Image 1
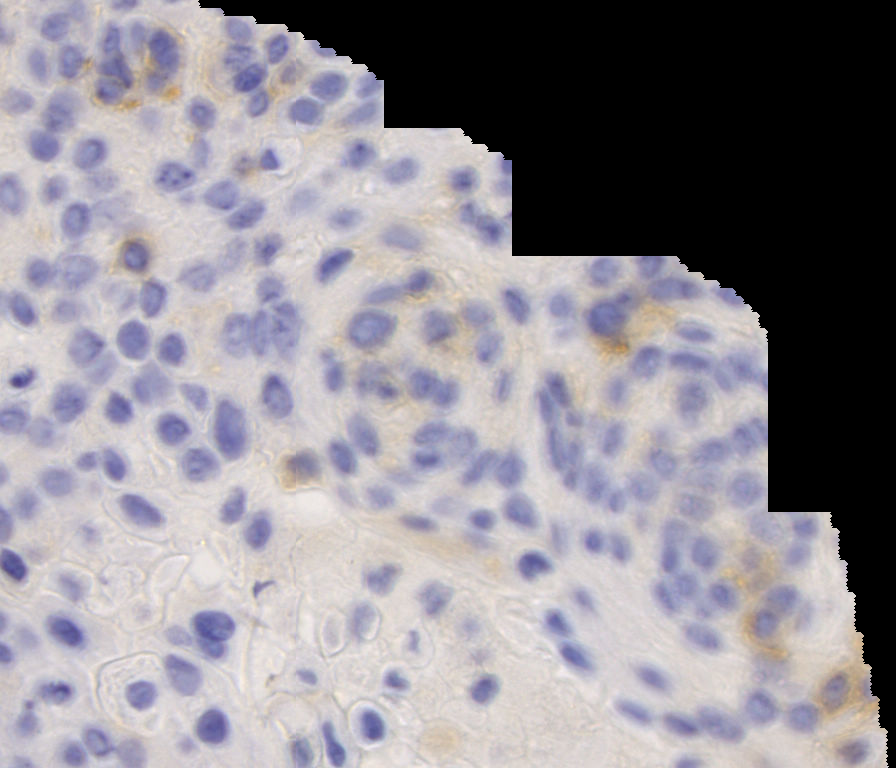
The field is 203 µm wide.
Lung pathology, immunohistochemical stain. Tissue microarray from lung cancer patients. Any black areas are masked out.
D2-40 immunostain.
Predominantly tumor cells.
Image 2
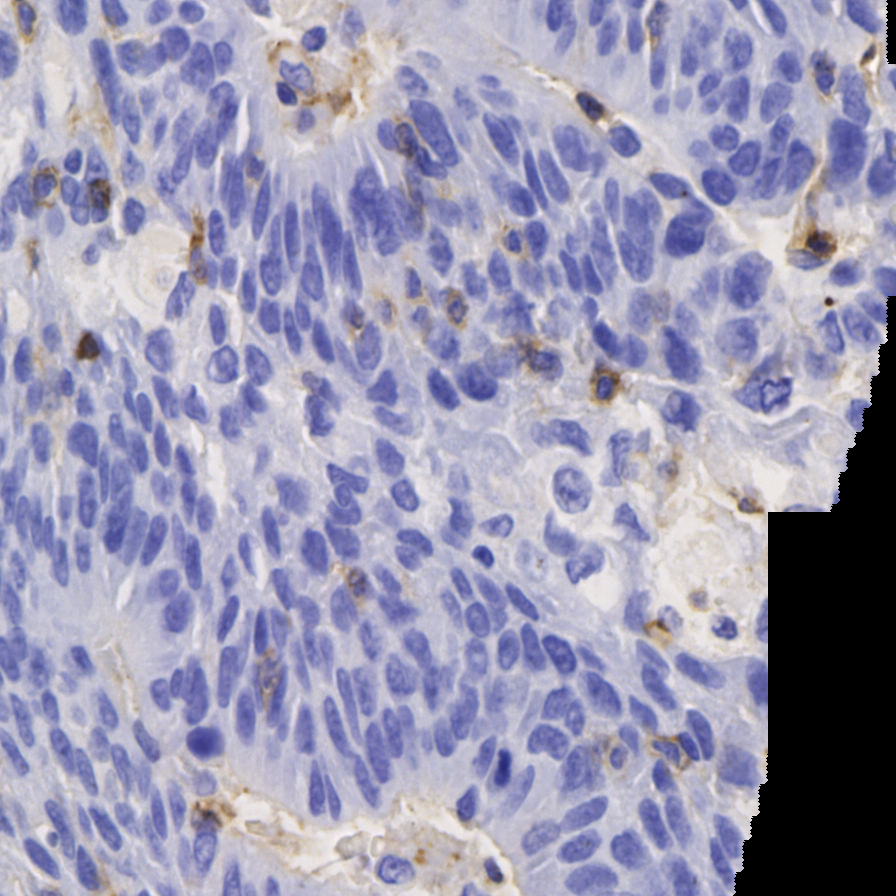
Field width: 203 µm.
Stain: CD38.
Tumor cells.
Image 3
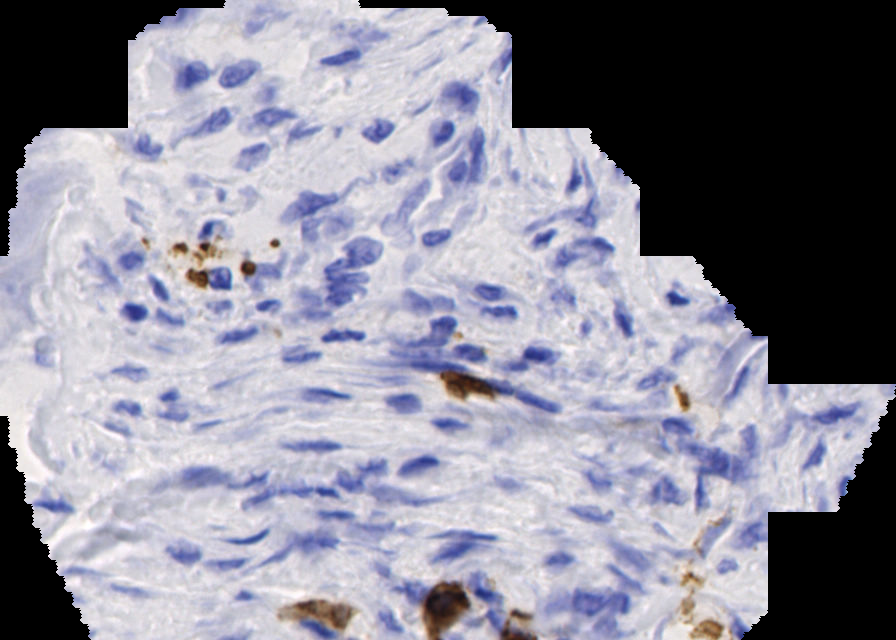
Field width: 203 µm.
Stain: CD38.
Stromal tissue.
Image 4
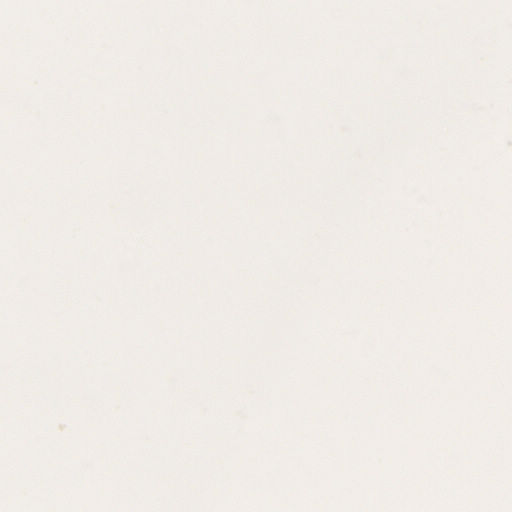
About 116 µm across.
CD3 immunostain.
Labeled "background".
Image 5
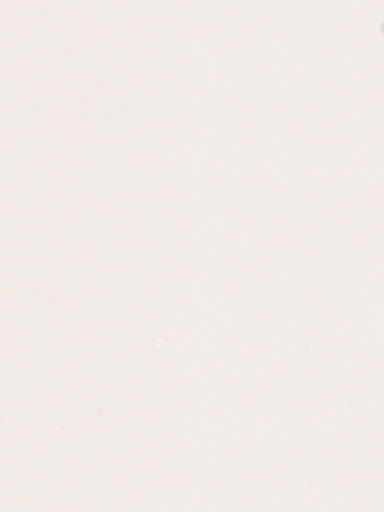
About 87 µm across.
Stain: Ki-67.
Labeled "background".